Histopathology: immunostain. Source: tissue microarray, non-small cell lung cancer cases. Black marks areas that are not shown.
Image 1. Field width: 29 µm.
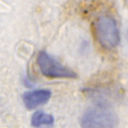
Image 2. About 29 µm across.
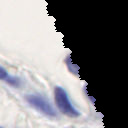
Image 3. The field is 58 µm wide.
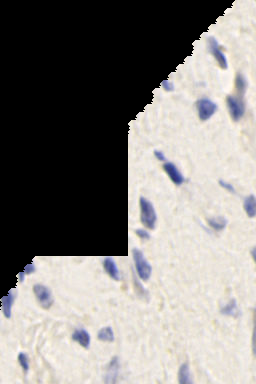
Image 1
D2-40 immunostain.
Predominantly alveolar tissue.
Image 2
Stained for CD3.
Tissue type: alveolar tissue.
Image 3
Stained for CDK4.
Predominantly stromal tissue.